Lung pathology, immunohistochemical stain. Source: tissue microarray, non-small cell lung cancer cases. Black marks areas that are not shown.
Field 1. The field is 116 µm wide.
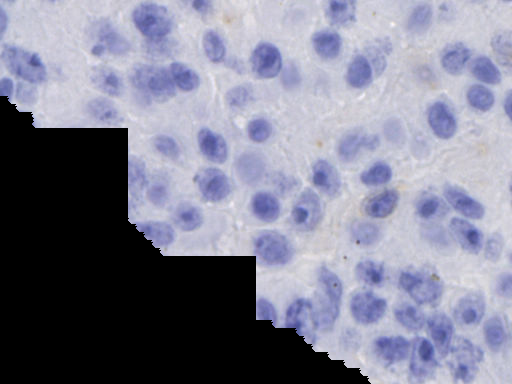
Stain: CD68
Tissue: tumor
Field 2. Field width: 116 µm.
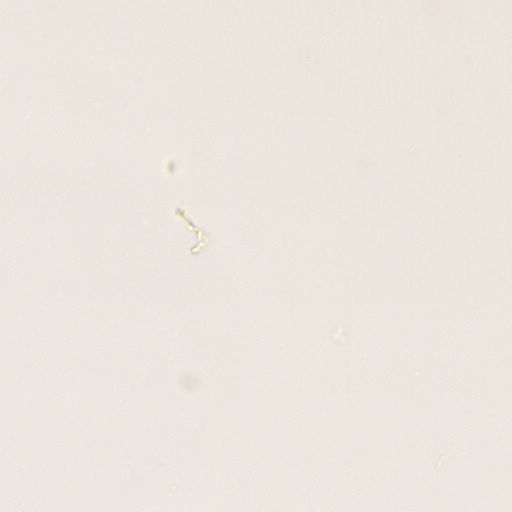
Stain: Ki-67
Tissue: background